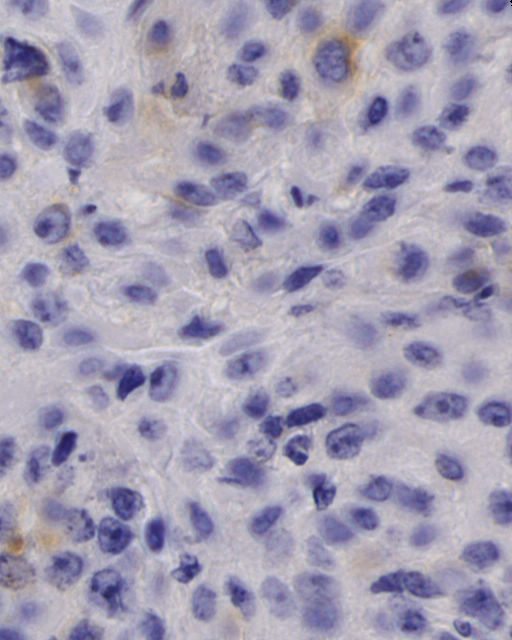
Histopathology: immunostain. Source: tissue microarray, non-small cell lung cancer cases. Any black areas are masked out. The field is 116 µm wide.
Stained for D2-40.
Predominantly tumor cells.